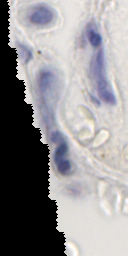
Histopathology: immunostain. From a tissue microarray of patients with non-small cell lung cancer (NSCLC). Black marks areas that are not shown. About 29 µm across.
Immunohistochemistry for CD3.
Predominantly alveoli.